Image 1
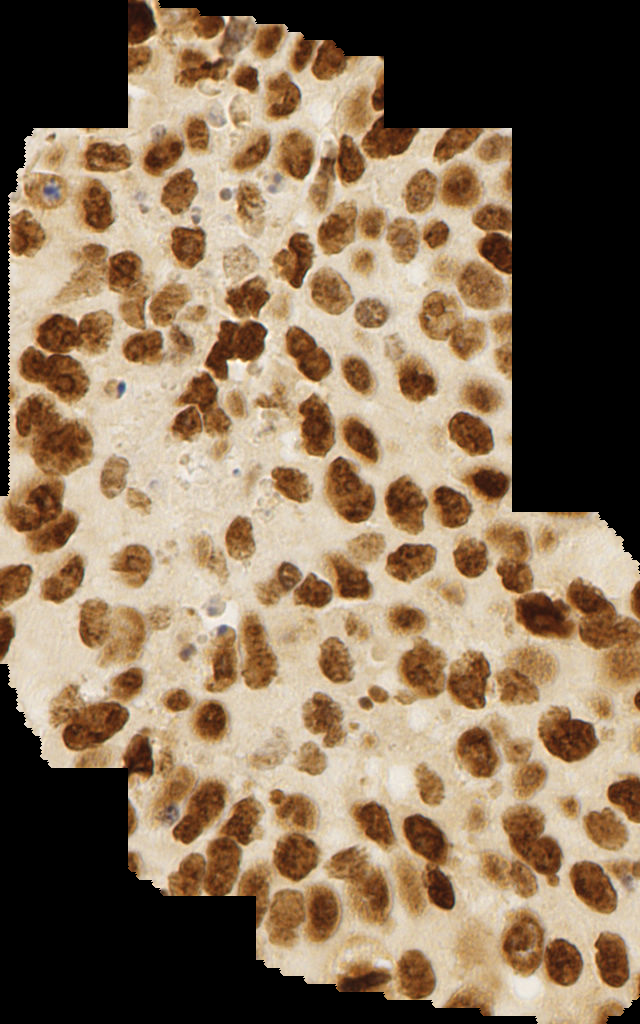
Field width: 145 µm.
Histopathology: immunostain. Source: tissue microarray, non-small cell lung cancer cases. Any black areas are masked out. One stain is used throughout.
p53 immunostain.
Tumor cells.
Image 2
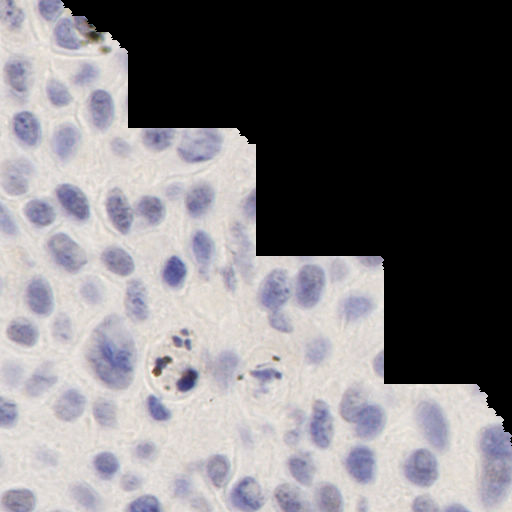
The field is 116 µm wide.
The region was marked as tumor cells.
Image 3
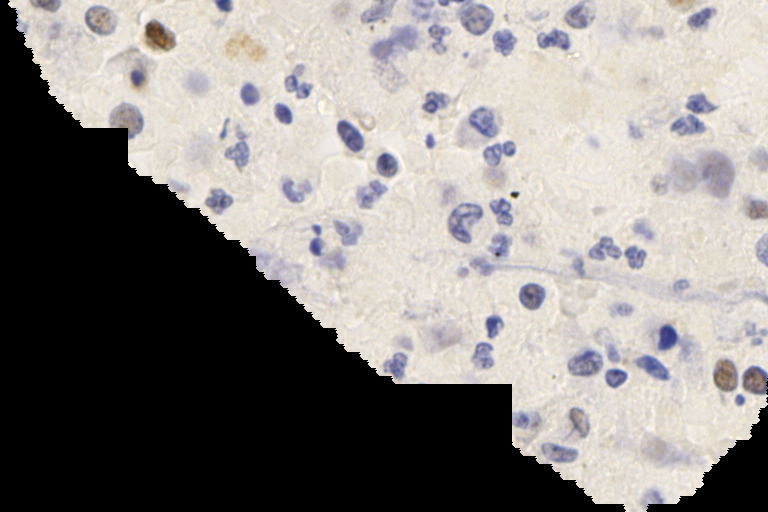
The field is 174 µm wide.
This field shows stromal tissue.
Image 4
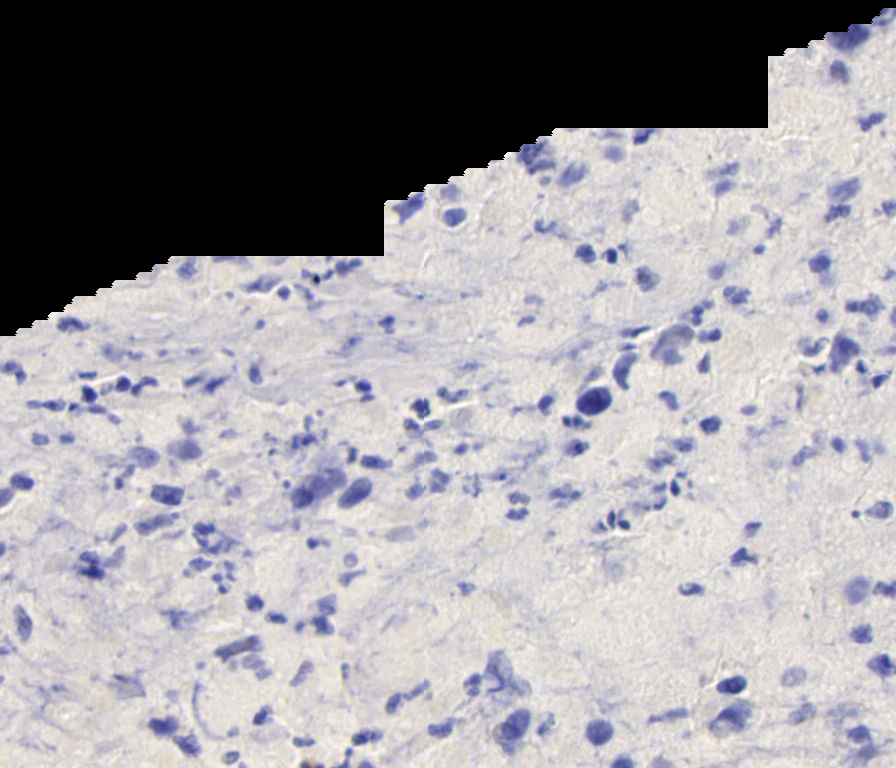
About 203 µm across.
Tissue type: stromal tissue.